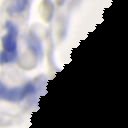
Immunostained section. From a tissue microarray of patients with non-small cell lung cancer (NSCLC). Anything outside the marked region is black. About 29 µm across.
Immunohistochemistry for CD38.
The region was marked as alveoli.